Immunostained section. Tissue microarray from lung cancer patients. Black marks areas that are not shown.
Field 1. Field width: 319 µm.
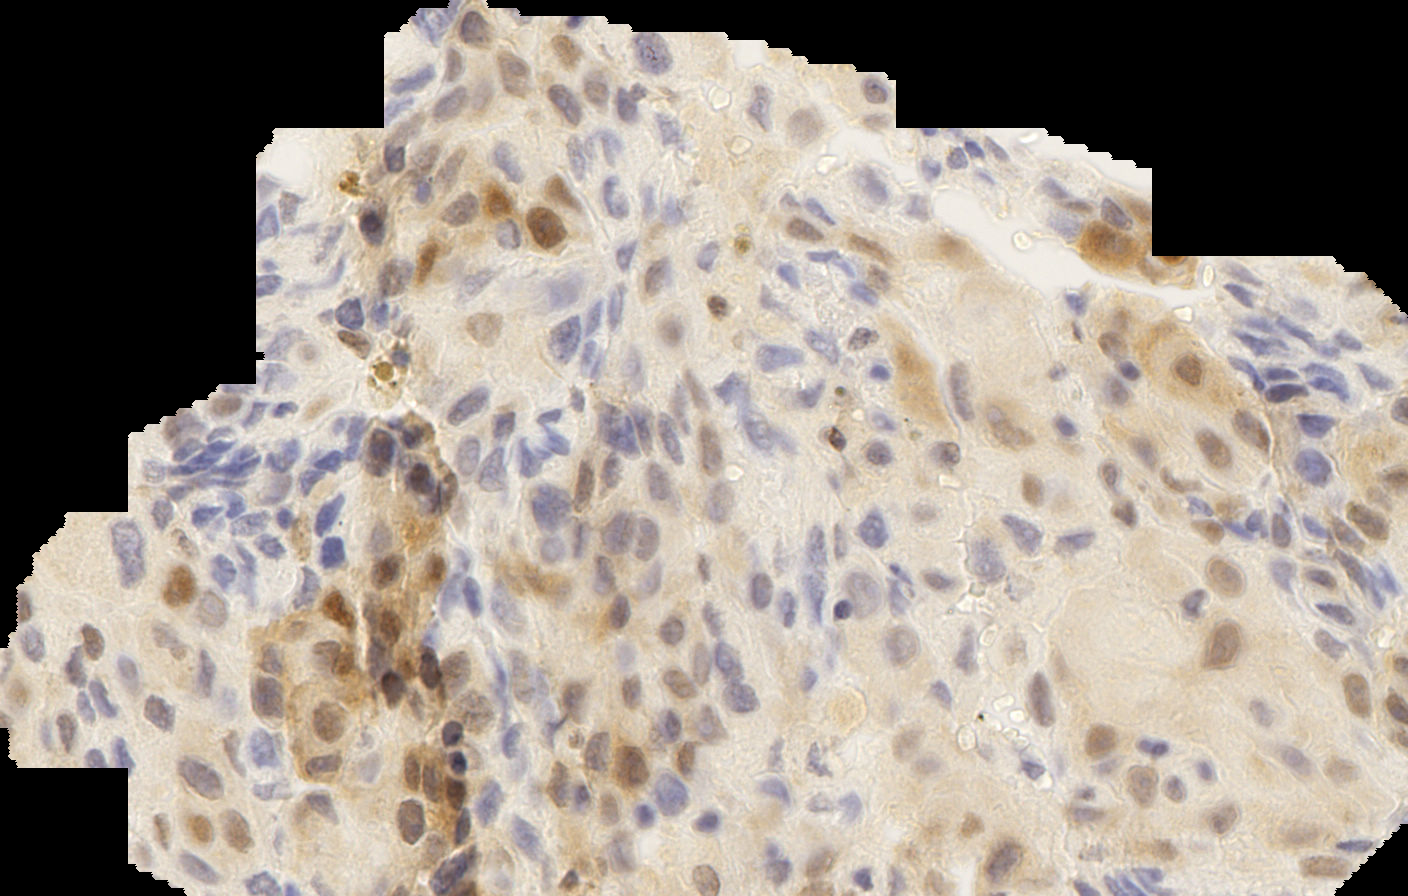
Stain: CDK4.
This field shows tumor.
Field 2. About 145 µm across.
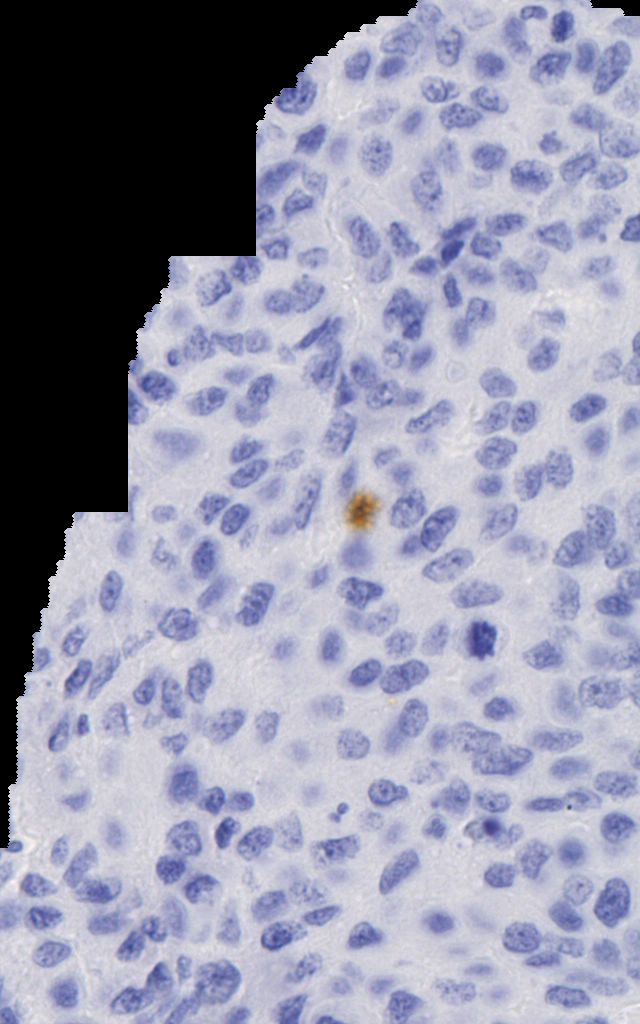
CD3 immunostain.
The field consists mainly of tumor.
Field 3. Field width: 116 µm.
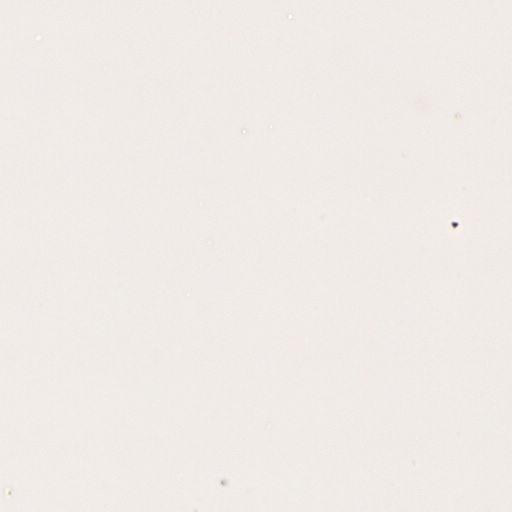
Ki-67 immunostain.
Background.